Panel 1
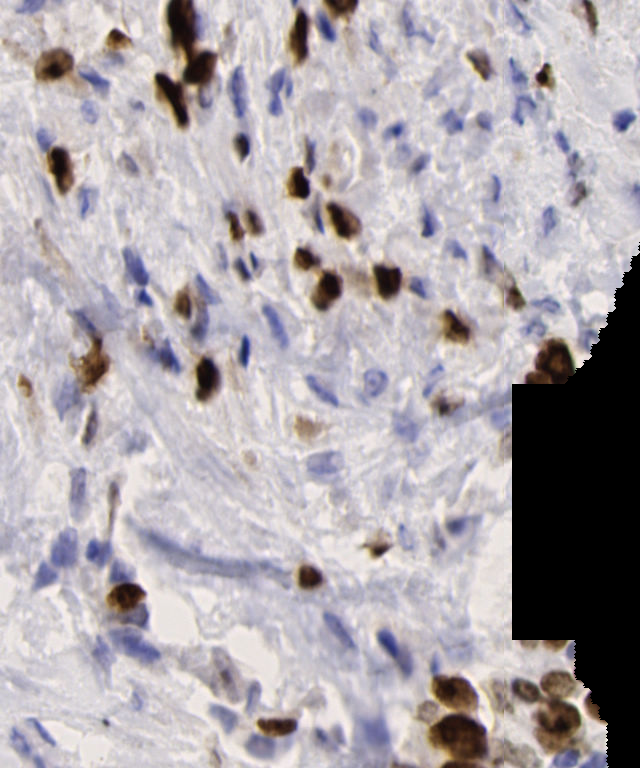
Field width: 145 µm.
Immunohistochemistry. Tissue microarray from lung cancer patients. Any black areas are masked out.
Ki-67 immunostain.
Predominantly stroma.
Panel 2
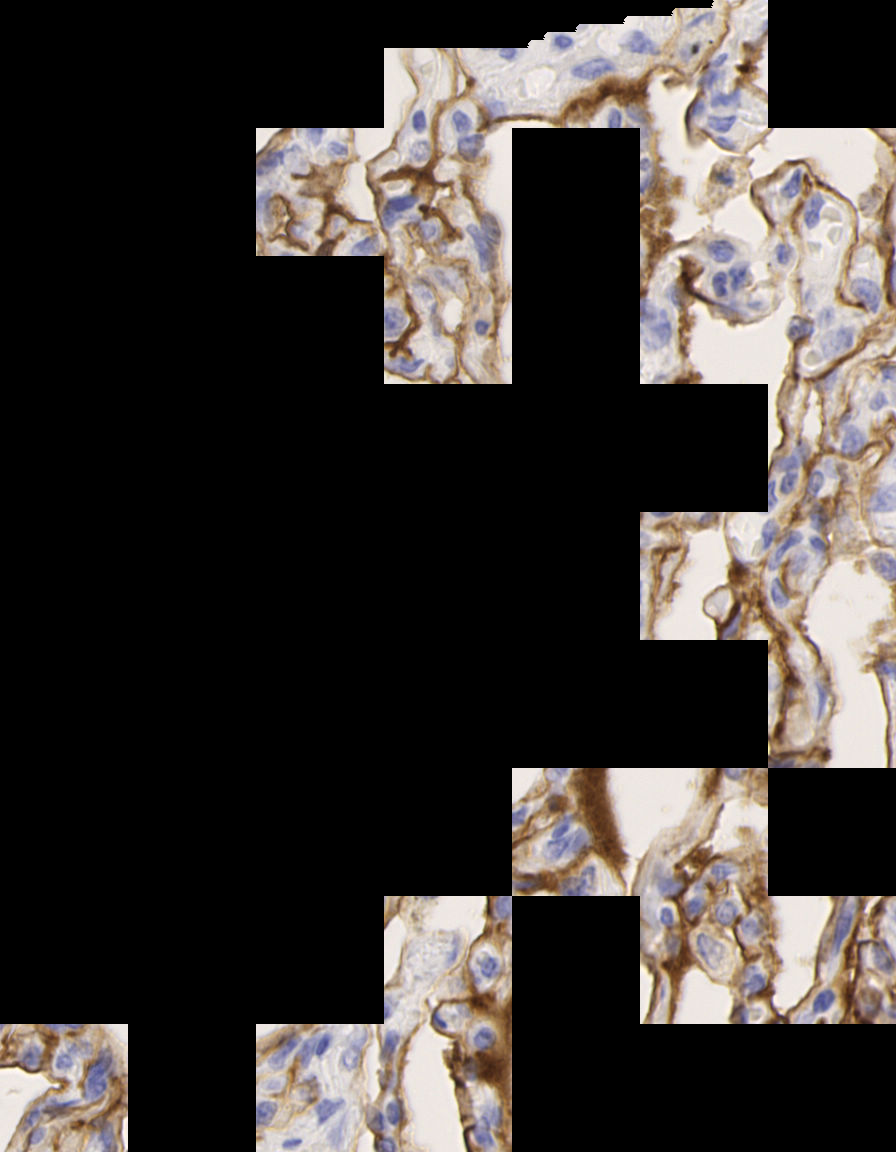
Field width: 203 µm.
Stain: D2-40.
Alveoli.